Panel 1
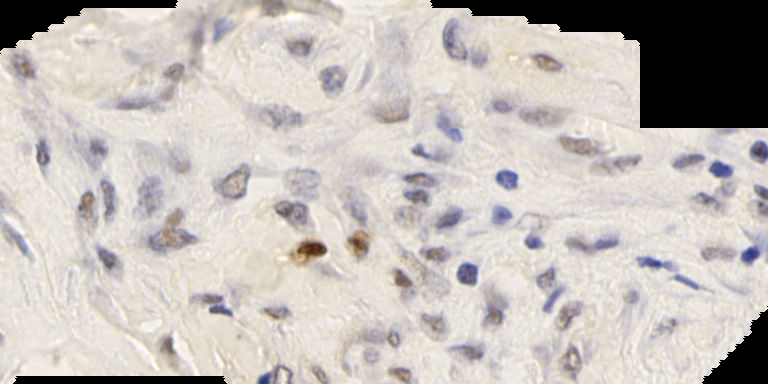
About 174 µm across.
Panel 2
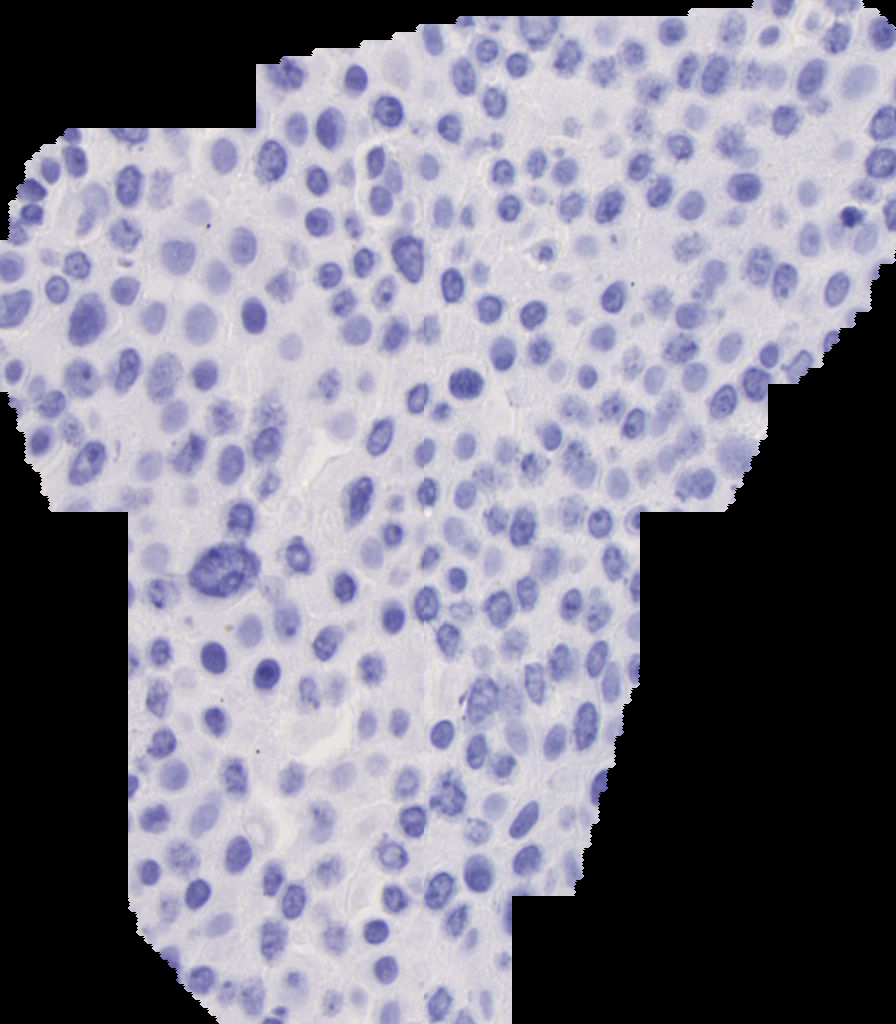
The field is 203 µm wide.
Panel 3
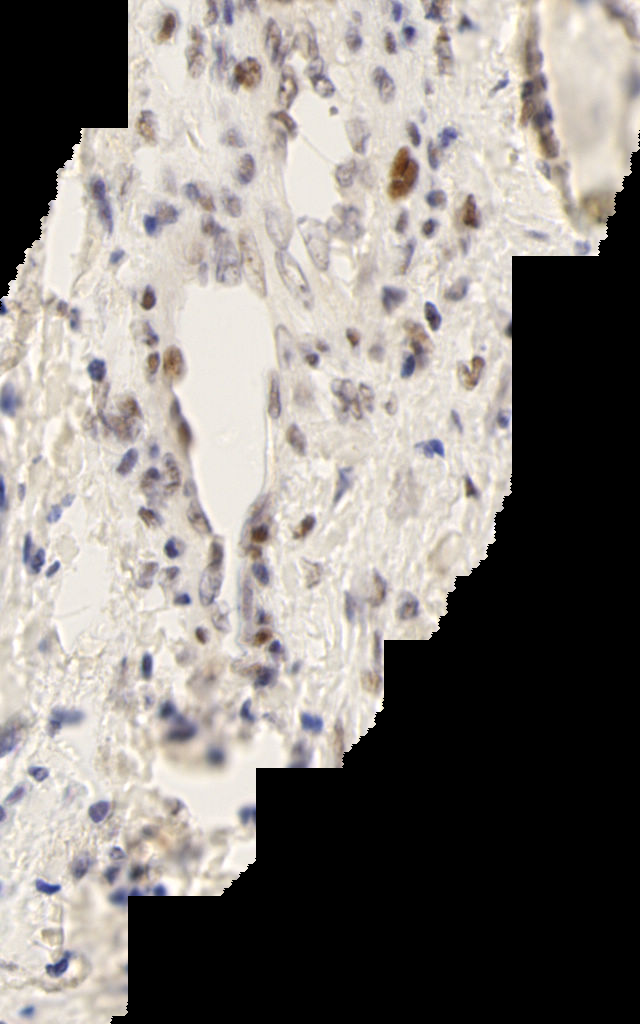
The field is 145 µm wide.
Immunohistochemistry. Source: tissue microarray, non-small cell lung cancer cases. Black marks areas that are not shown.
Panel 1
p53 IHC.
Tissue type: stromal tissue.
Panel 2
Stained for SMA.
The region was marked as tumor cells.
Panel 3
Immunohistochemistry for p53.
Tissue type: stromal tissue.